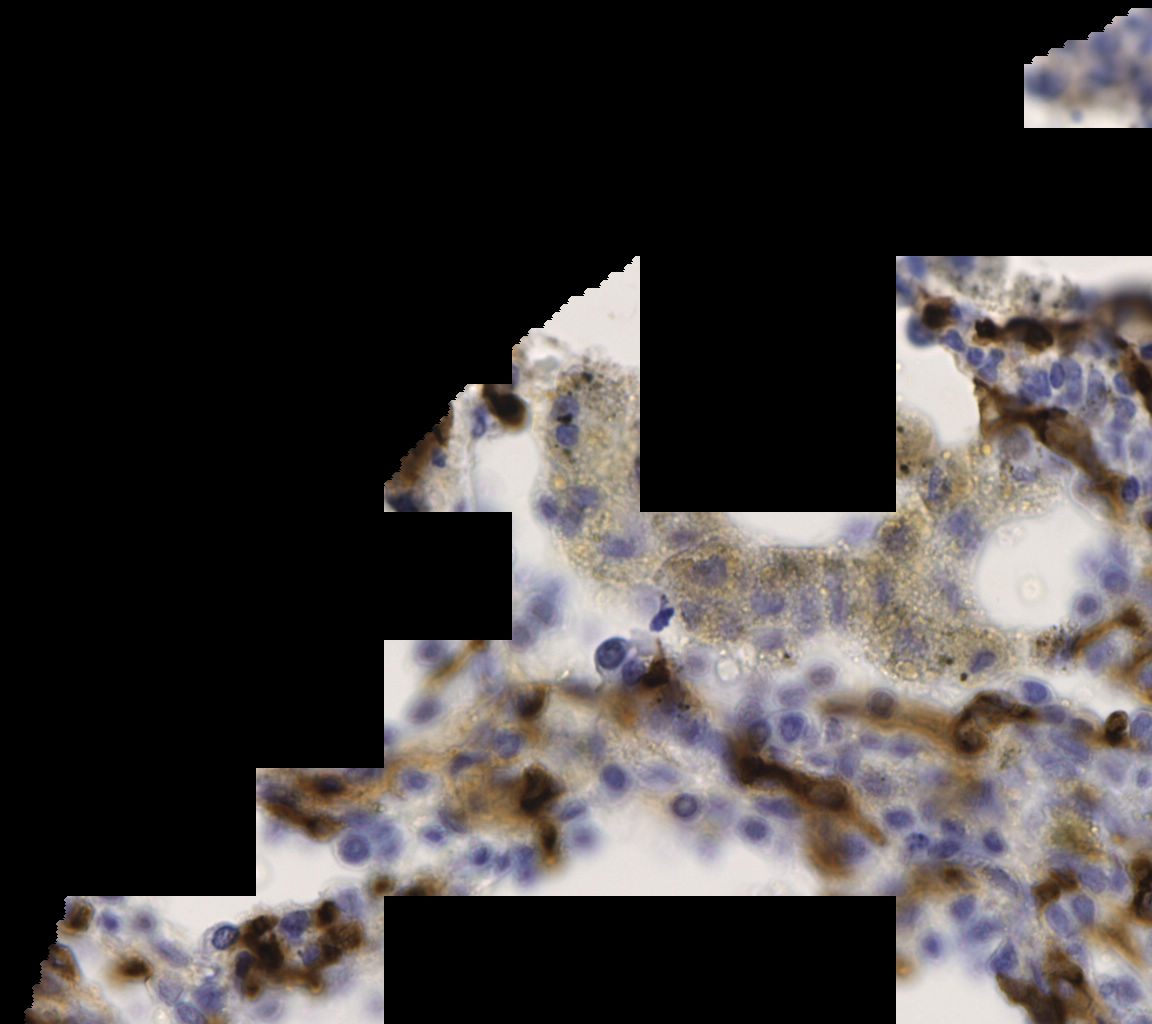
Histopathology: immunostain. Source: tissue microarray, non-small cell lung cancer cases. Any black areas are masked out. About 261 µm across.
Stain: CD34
Tissue: alveoli